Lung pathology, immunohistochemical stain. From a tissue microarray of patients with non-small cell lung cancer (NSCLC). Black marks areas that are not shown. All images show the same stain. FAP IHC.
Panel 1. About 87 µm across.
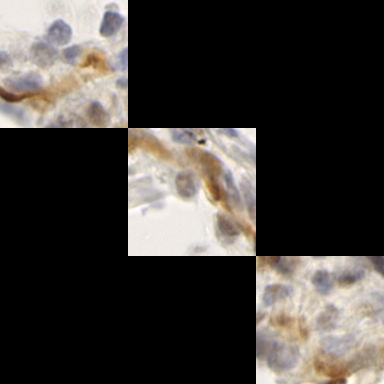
The field consists mainly of alveoli.
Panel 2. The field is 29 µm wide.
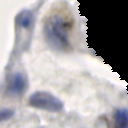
The field consists mainly of alveoli.
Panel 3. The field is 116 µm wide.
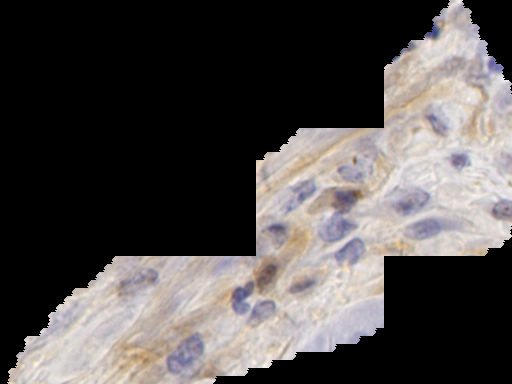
Predominantly stroma.
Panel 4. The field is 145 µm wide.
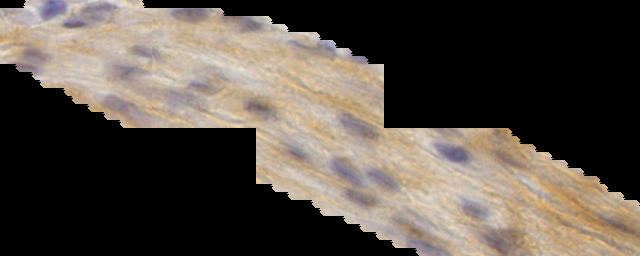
This field shows stroma.
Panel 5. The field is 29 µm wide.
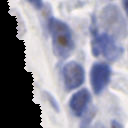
The region was marked as tumor cells.
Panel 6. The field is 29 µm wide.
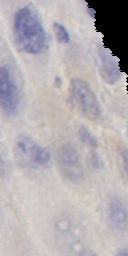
Predominantly tumor cells.